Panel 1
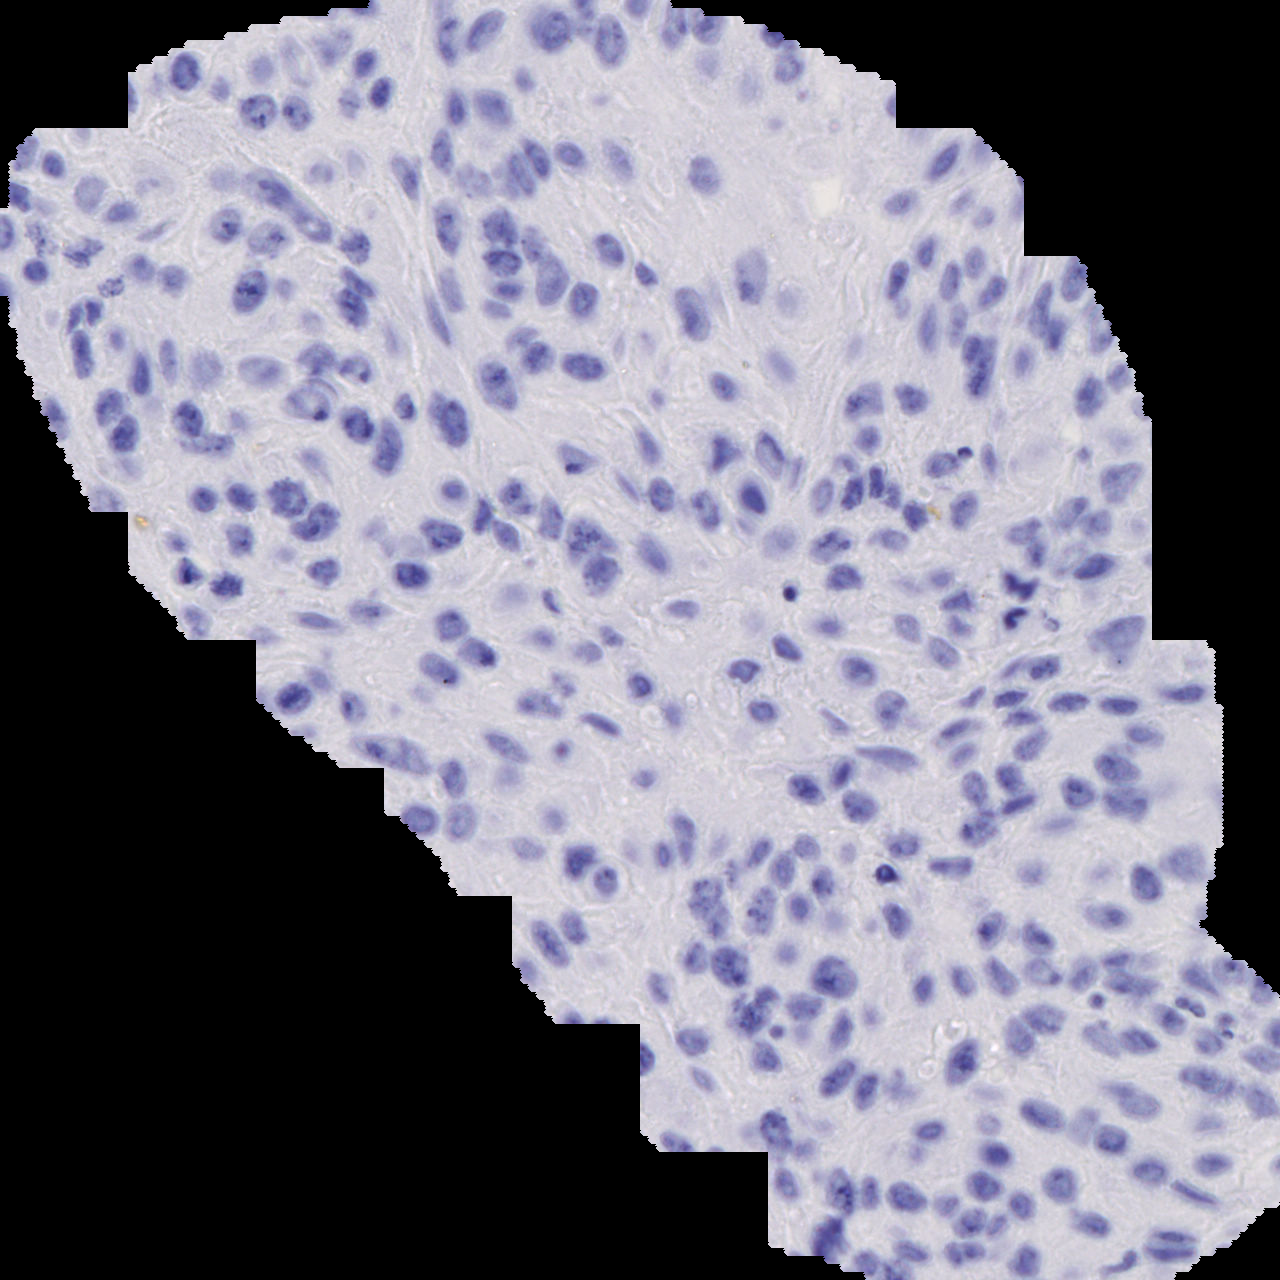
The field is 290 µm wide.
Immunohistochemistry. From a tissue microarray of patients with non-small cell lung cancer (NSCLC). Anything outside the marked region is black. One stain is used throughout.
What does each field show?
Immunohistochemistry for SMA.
Tumor tissue.
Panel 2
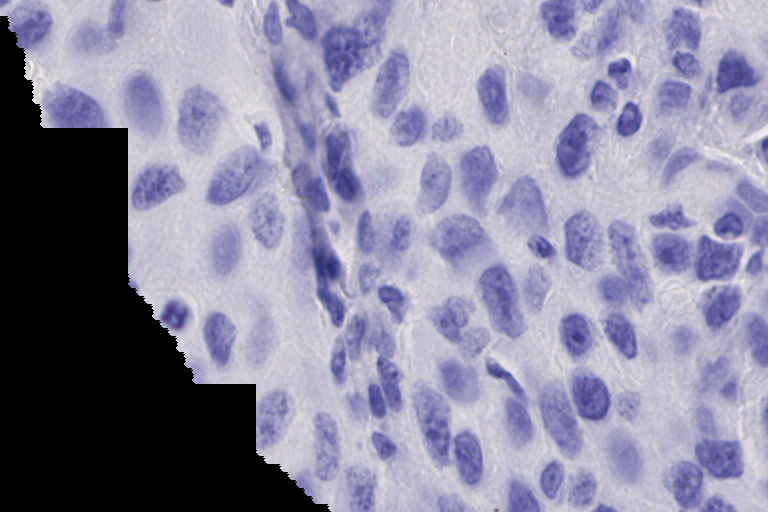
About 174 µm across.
Tumor tissue.